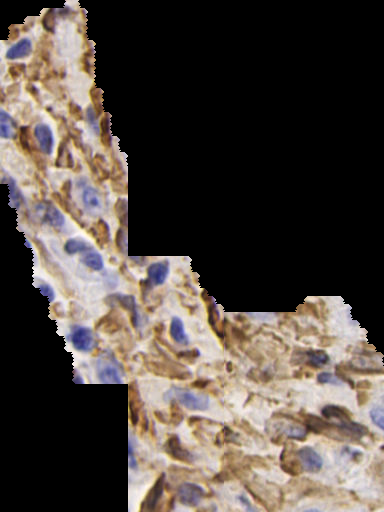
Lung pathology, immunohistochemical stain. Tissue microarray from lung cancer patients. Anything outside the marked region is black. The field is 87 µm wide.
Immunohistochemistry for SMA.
This field shows stromal tissue.